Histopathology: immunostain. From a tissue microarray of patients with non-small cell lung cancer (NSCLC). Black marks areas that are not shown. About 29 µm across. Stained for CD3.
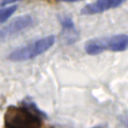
The field consists mainly of alveoli.